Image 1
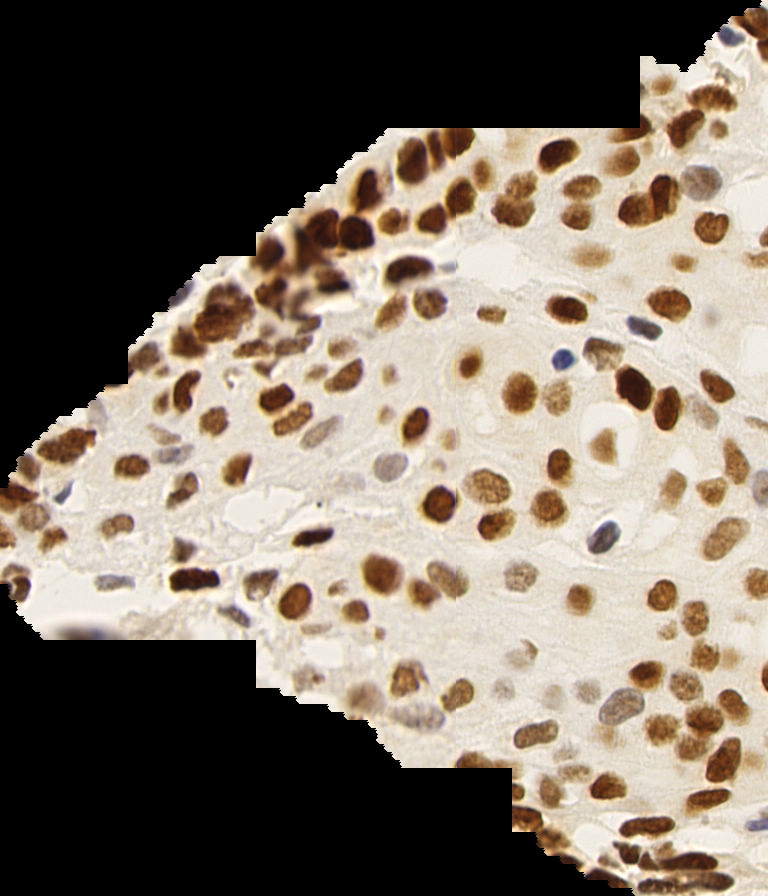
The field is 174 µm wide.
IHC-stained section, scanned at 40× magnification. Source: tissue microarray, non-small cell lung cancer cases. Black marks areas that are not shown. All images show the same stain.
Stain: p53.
The region was marked as tumor.
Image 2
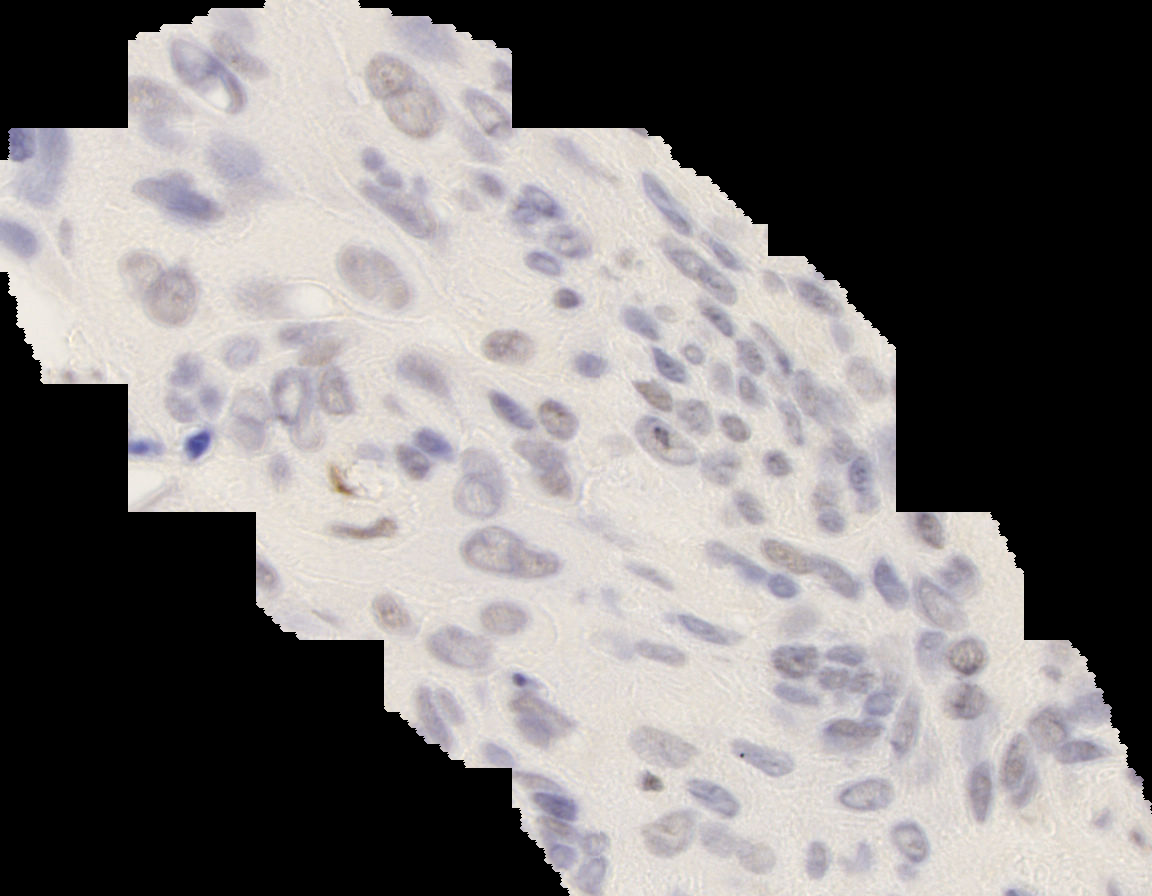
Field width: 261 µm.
The region was marked as tumor.